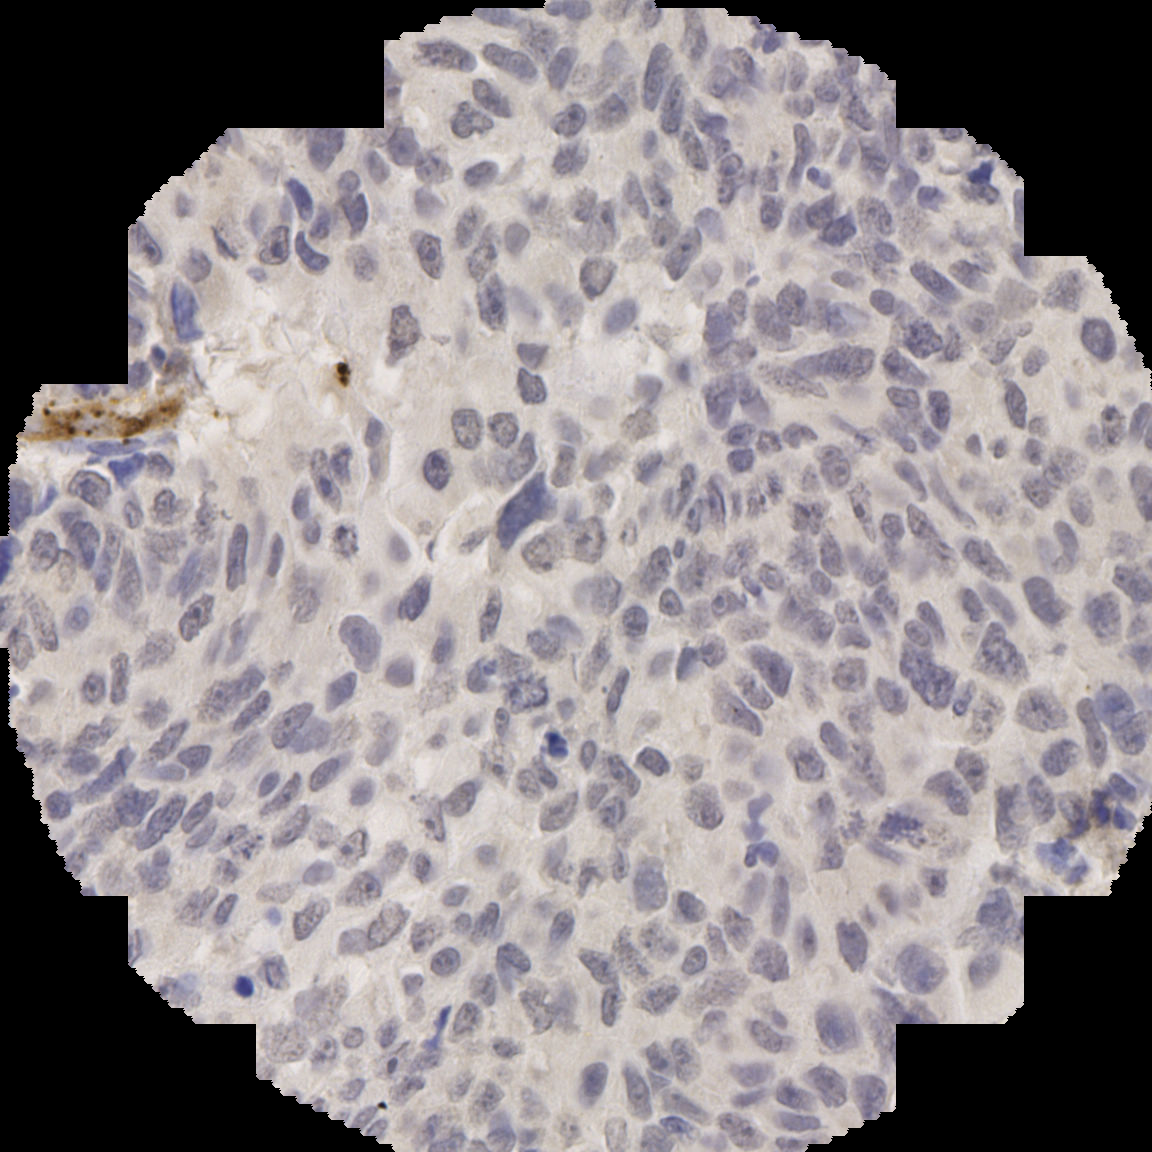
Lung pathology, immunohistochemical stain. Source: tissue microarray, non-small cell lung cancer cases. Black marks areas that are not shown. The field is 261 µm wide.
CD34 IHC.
The field consists mainly of tumor cells.